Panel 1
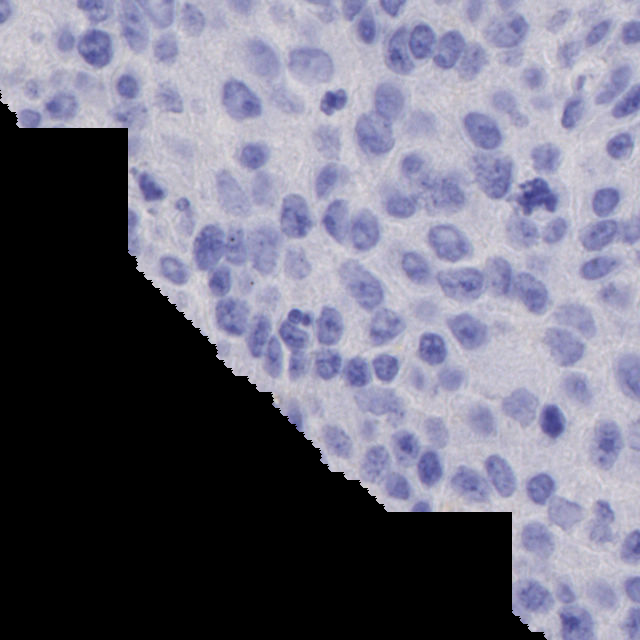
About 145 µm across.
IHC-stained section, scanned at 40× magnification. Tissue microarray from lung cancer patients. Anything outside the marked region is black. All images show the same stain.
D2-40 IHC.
Predominantly tumor.
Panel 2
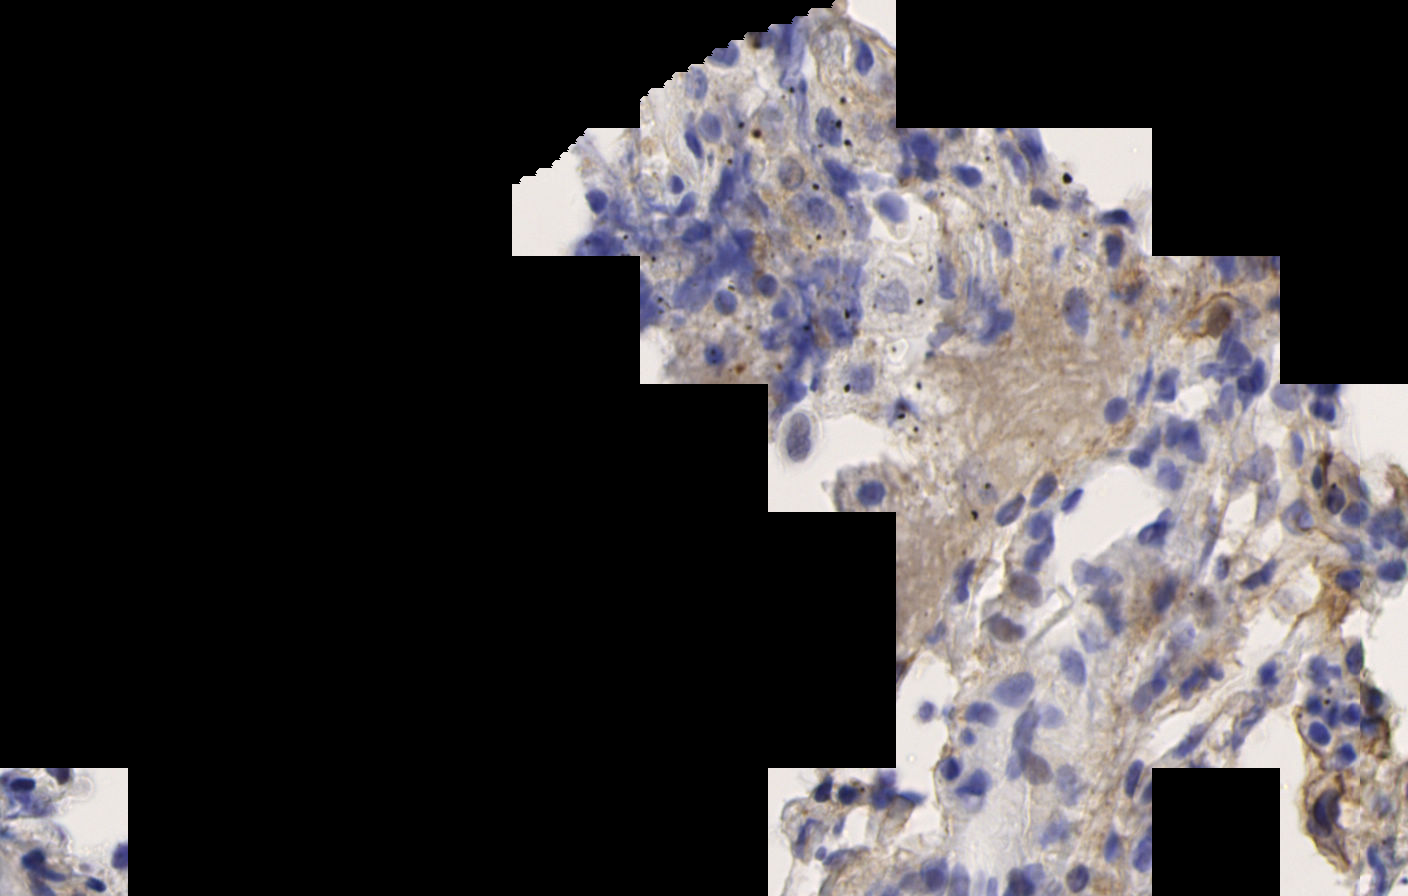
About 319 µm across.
Alveoli.